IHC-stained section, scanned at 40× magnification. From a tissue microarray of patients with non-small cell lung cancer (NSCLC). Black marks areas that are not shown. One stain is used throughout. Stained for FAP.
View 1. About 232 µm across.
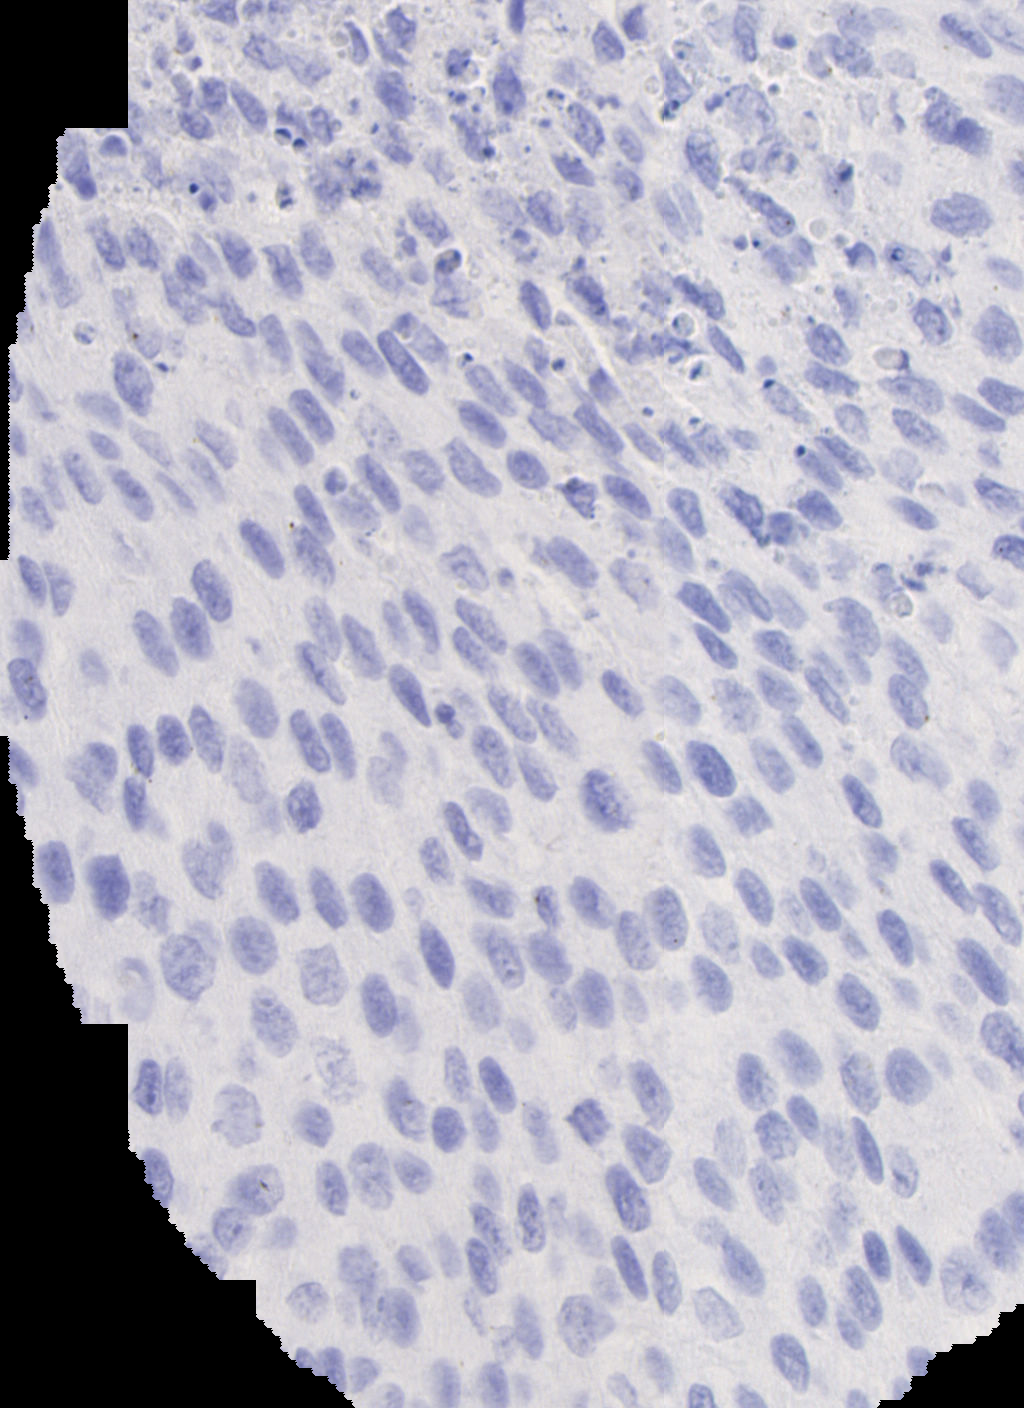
Predominantly tumor.
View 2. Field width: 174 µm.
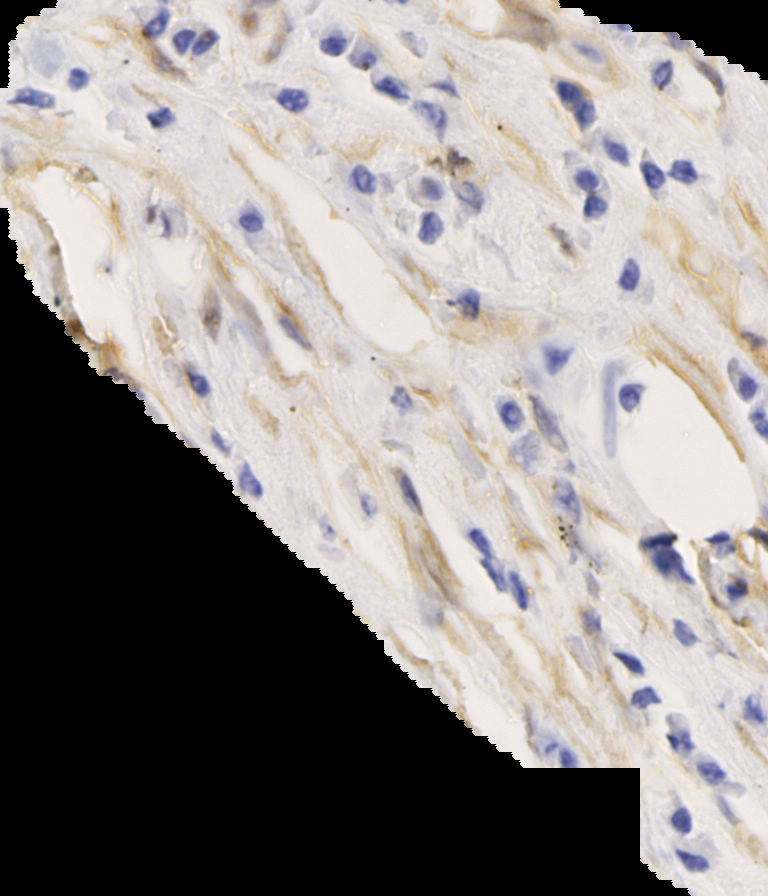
This field shows stroma.